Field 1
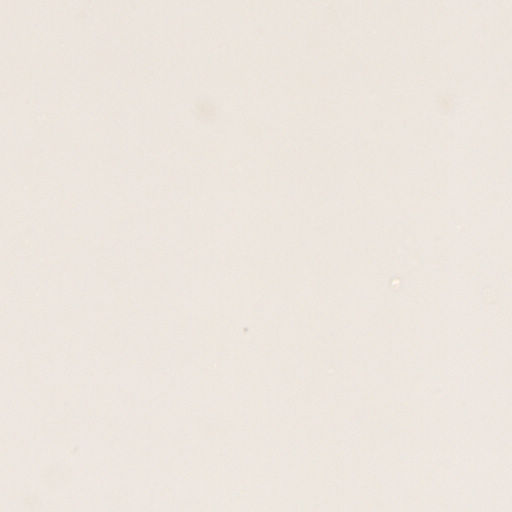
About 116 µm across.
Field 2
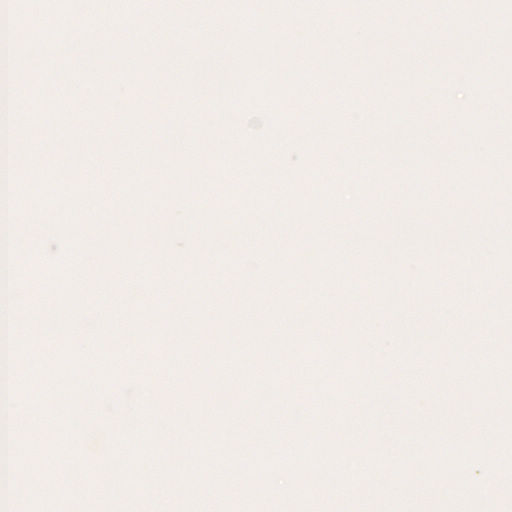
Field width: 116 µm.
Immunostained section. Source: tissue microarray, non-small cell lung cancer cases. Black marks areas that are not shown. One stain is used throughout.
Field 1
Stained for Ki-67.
Labeled "background".
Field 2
Background.